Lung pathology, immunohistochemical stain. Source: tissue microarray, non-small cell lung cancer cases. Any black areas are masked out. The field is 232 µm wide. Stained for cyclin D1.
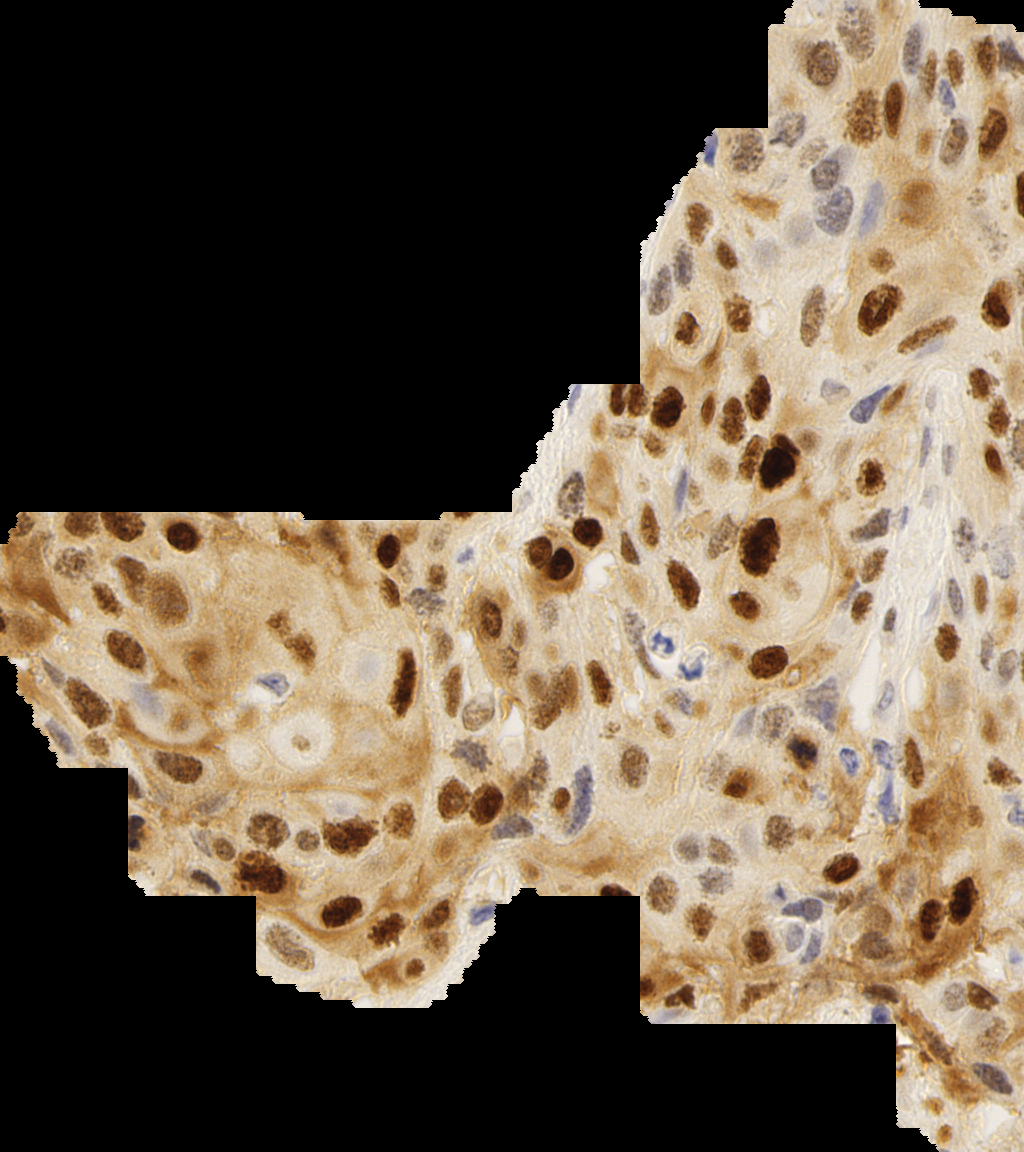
Tumor cells.